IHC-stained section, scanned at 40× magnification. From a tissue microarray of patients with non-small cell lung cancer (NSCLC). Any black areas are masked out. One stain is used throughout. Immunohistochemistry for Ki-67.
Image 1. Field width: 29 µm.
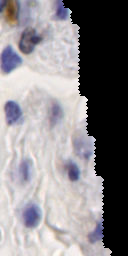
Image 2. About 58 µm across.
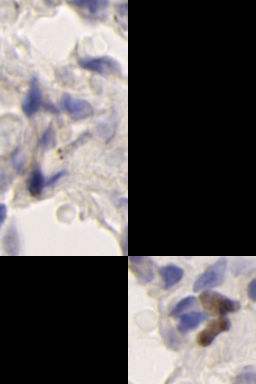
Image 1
The field consists mainly of alveoli.
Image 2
The region was marked as alveoli.